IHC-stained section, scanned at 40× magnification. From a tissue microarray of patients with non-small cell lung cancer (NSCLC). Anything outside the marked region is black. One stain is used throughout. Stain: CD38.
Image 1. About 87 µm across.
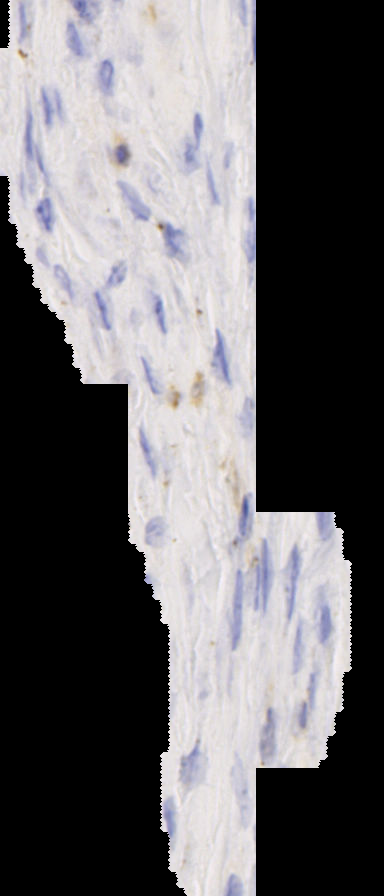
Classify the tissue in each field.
Stroma.
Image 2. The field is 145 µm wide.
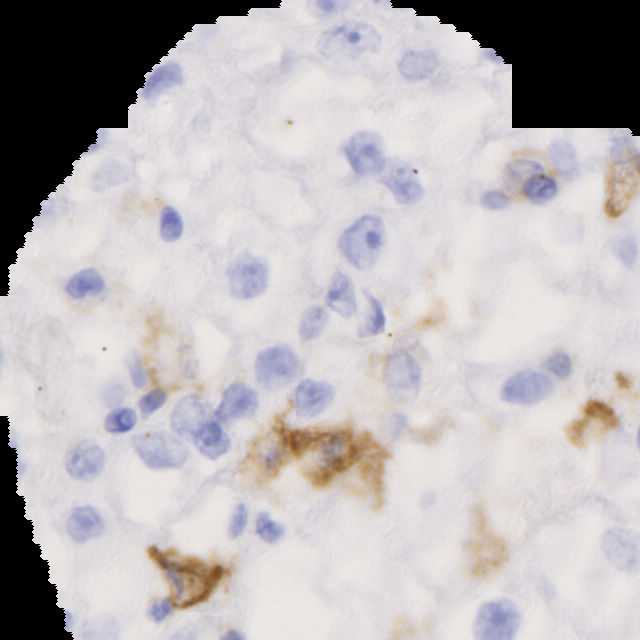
Tumor cells.